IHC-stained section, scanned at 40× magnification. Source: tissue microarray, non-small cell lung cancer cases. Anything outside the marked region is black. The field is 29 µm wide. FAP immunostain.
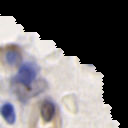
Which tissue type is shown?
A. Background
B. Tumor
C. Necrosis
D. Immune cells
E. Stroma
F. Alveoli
F. Alveoli